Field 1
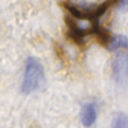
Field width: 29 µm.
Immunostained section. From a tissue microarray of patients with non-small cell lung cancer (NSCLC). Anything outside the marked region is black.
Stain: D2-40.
This field shows alveoli.
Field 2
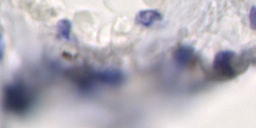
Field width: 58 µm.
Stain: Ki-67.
The field consists mainly of alveoli.
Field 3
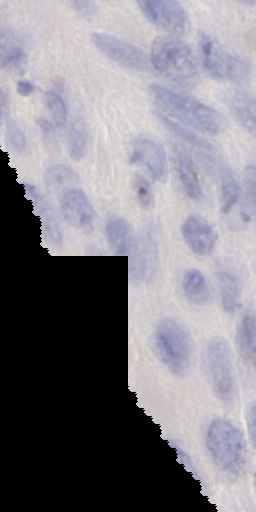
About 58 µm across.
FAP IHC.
Predominantly stroma.